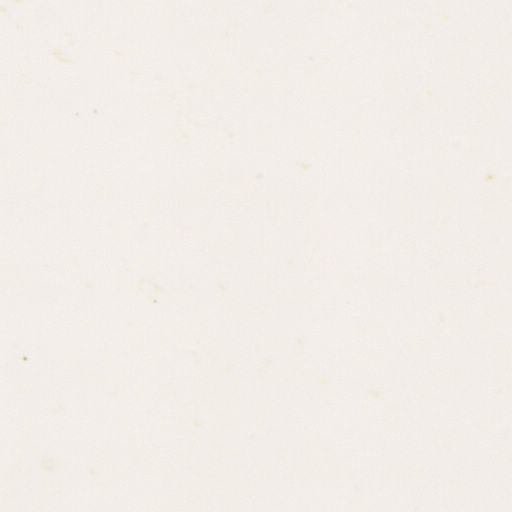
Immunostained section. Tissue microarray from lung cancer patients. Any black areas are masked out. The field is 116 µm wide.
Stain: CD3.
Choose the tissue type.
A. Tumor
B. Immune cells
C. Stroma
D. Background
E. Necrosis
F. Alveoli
D. Background